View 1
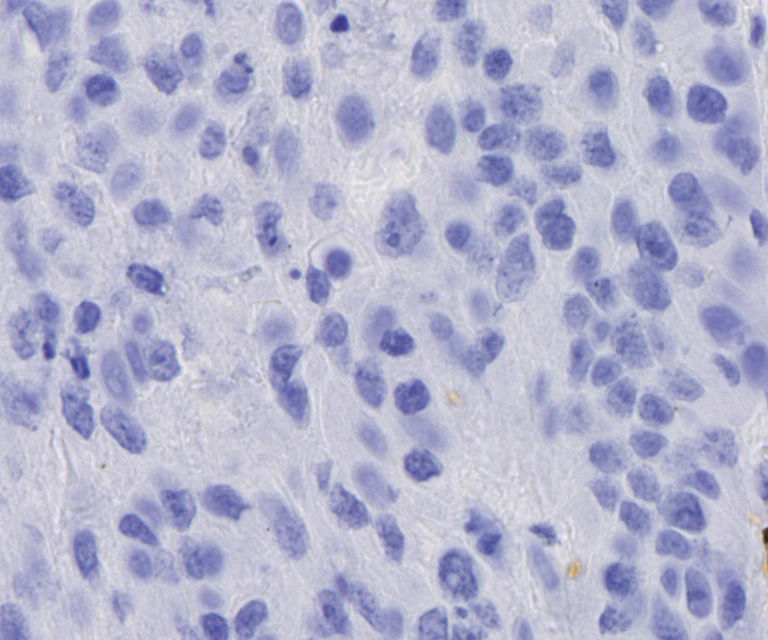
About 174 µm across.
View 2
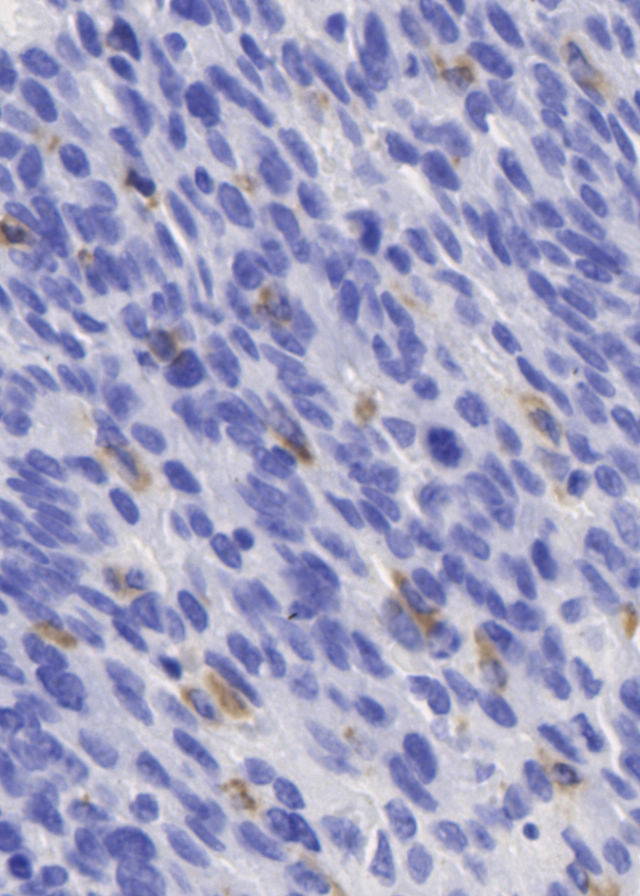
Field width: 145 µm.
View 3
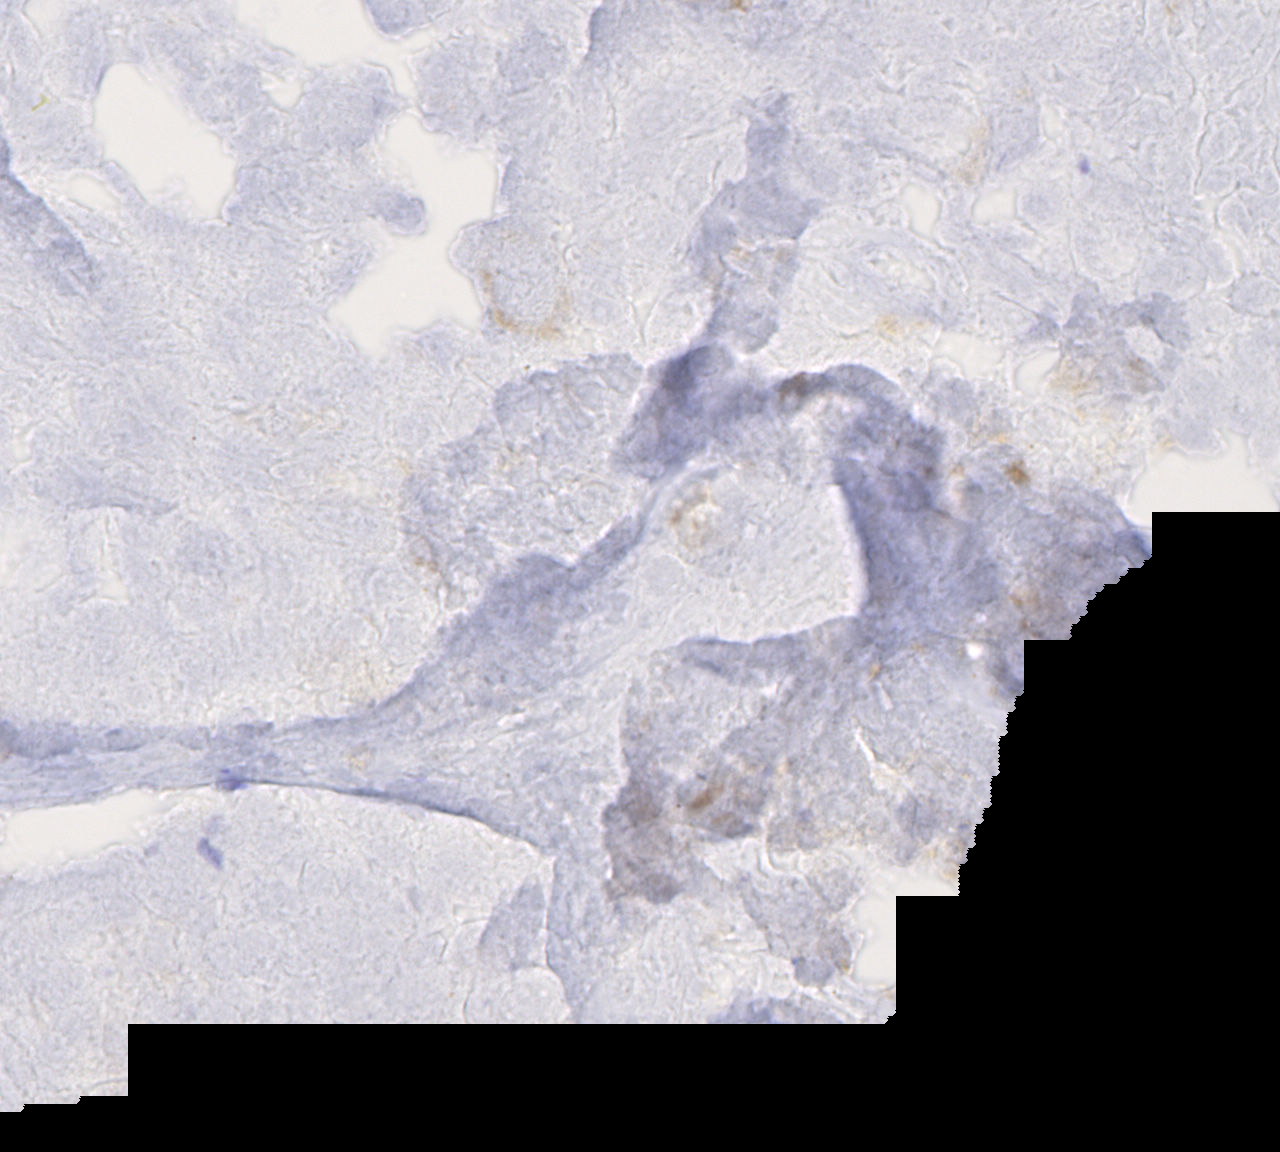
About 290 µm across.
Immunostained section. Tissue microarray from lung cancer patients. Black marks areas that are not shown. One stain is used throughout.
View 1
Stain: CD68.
{"tissue": "tumor"}
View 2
{"tissue": "tumor"}
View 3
{"tissue": "necrosis"}